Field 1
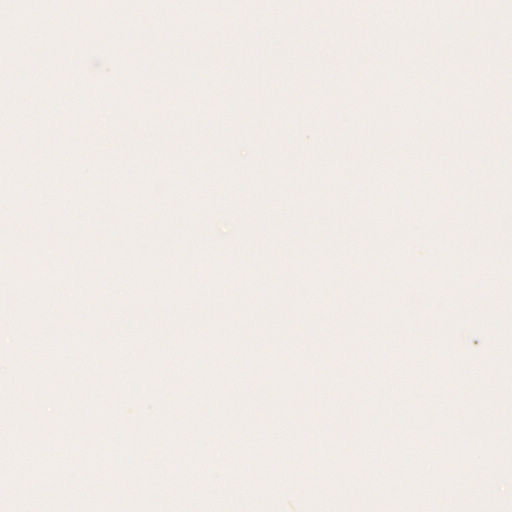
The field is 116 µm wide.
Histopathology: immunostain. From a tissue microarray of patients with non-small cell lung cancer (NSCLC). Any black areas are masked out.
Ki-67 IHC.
{"tissue": "background"}
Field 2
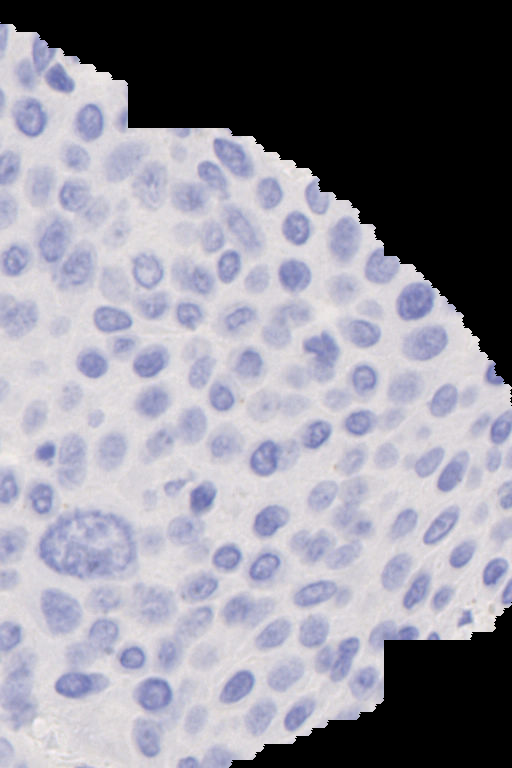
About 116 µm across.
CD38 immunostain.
{"tissue": "tumor"}